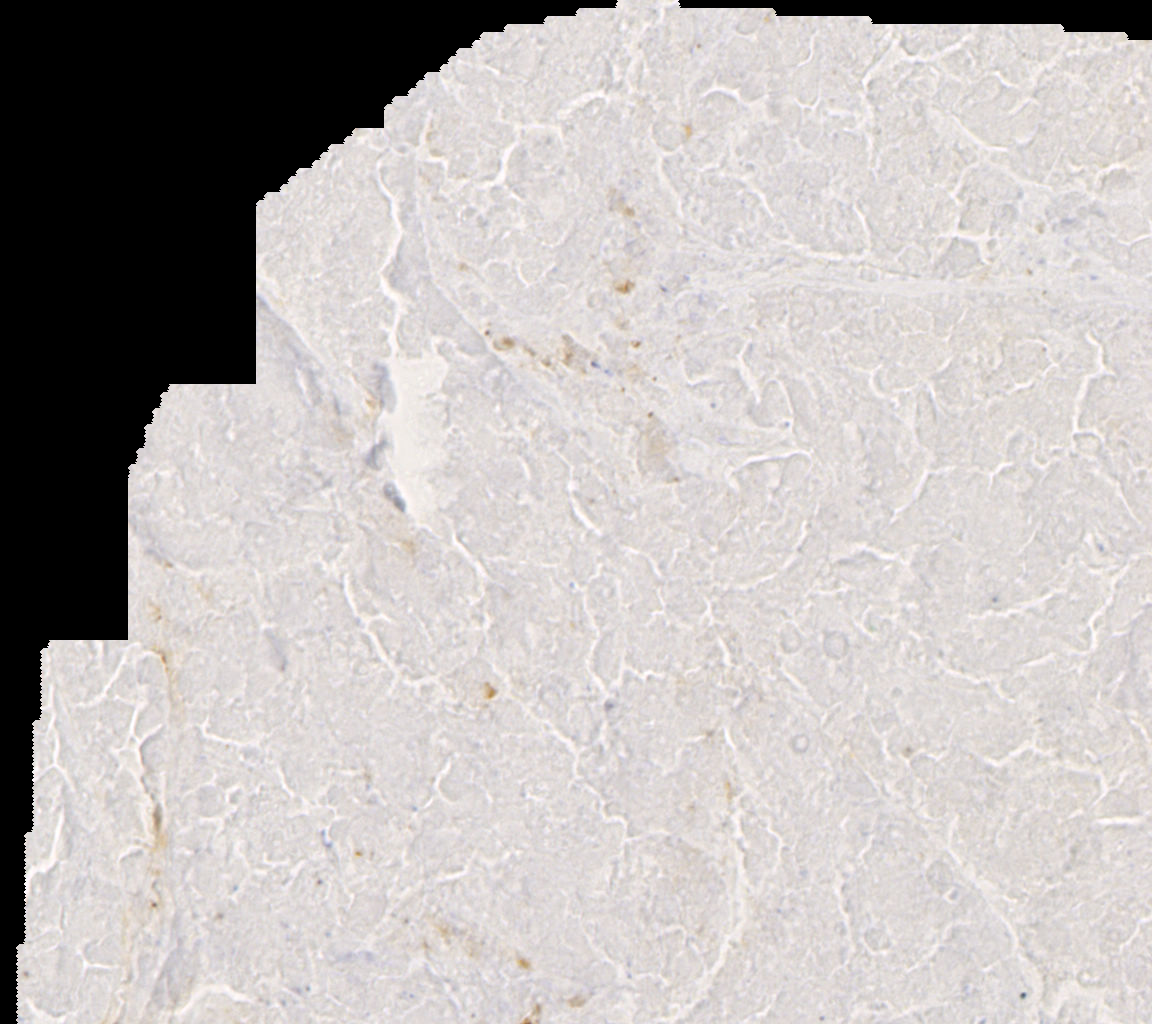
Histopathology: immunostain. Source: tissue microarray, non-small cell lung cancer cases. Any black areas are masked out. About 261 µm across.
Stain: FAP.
Predominantly necrotic tissue.